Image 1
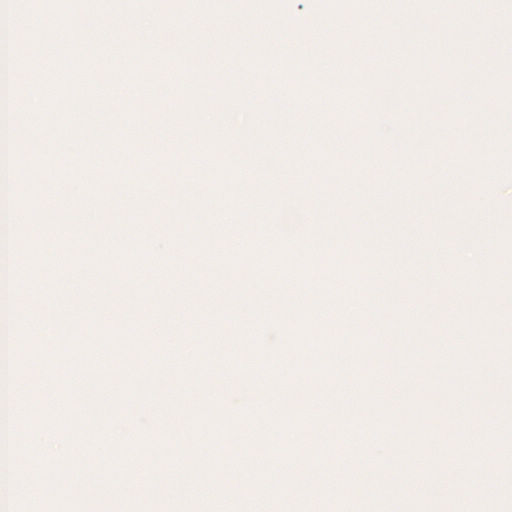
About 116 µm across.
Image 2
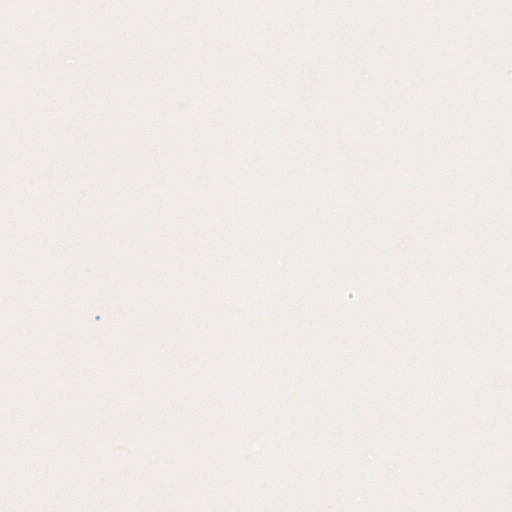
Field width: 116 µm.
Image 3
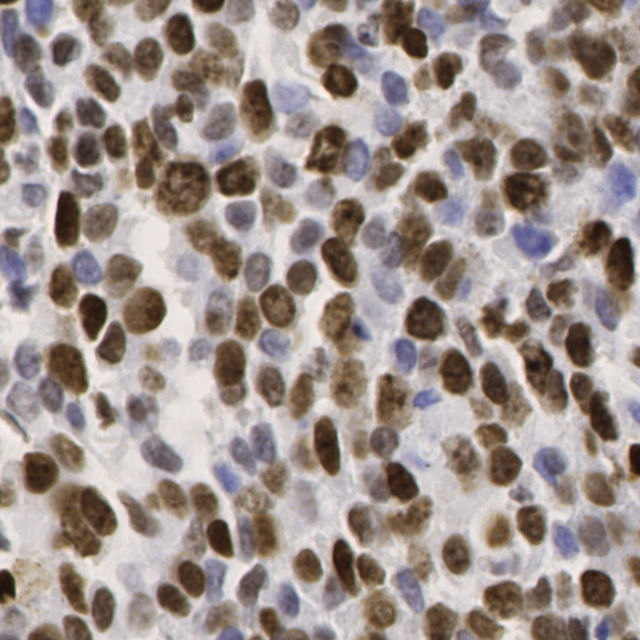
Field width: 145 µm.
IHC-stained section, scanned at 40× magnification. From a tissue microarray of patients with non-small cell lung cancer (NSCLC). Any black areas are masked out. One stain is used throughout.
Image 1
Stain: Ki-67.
Tissue type: background.
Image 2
Tissue type: background.
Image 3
Predominantly tumor cells.